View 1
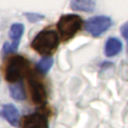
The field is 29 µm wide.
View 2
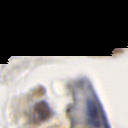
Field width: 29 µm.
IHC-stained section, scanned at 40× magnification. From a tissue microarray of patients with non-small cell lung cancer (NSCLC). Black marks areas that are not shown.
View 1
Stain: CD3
Tissue: alveoli
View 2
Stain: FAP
Tissue: alveoli